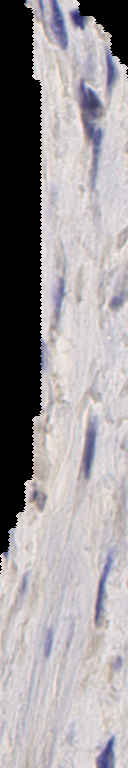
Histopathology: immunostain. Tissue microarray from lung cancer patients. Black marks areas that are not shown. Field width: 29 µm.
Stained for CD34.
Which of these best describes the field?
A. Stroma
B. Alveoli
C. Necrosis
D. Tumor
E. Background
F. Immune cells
A. Stroma